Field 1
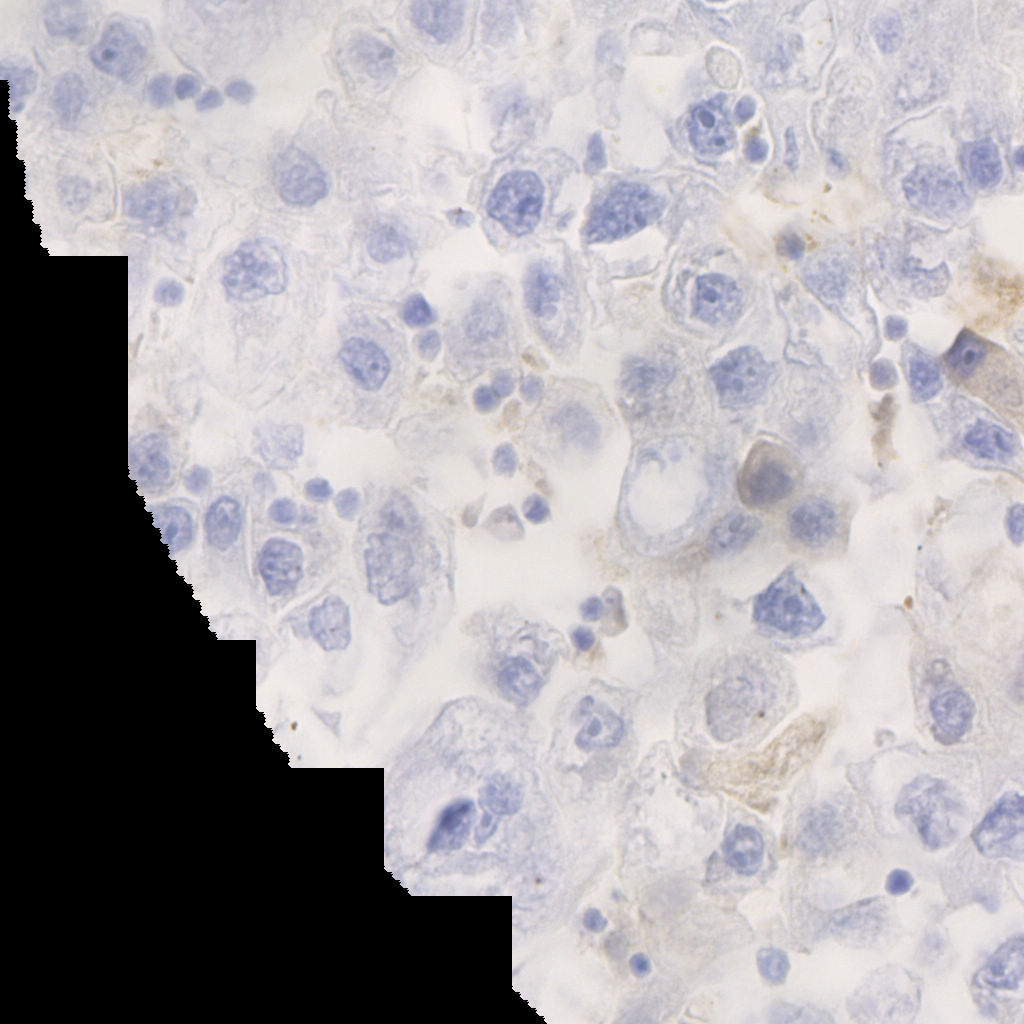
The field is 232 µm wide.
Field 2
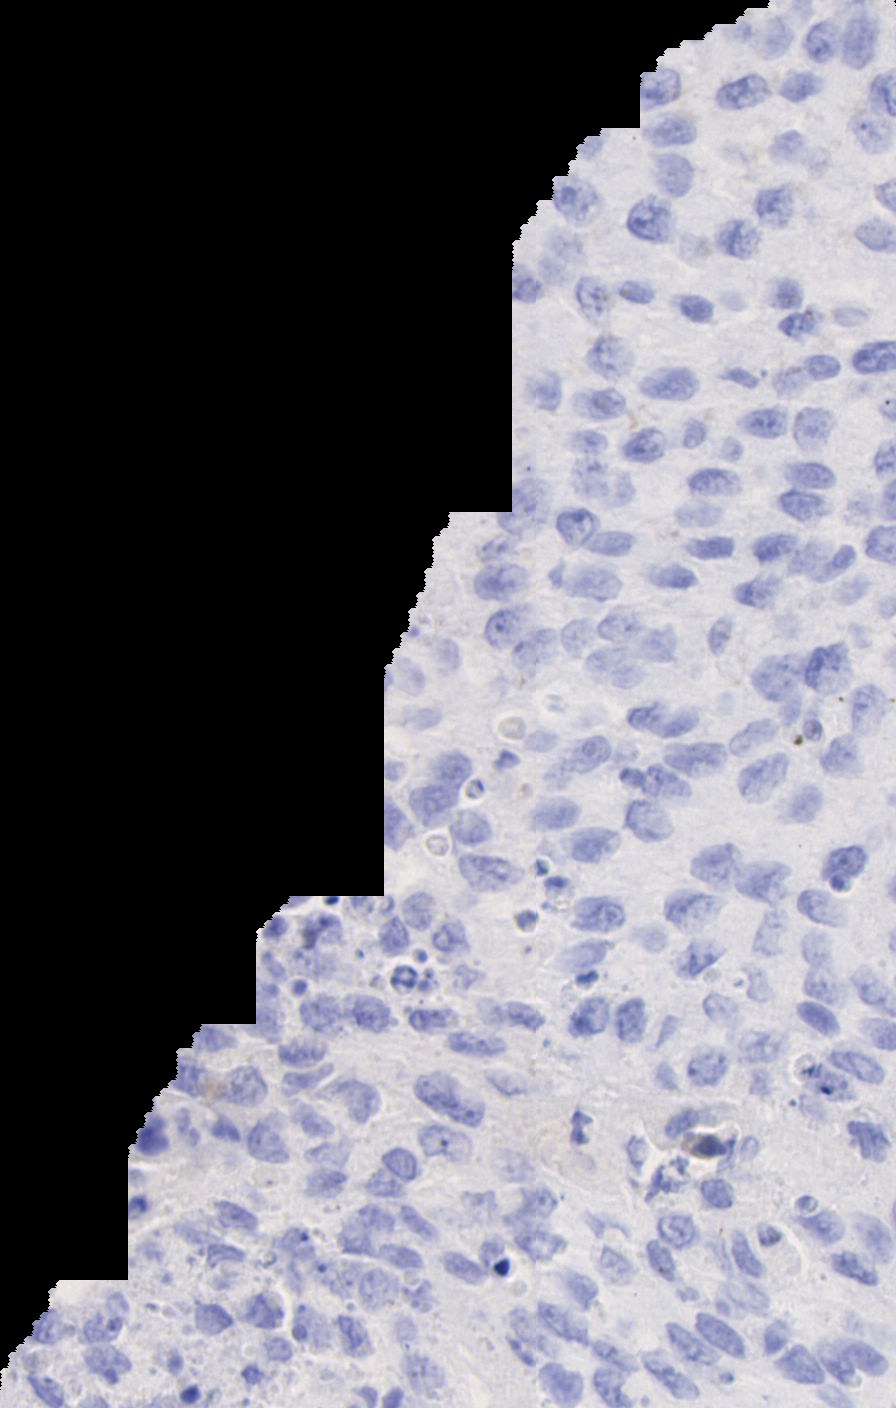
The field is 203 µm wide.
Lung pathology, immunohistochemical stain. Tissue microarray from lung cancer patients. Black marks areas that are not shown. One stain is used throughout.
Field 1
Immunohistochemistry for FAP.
The field consists mainly of tumor tissue.
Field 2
Predominantly tumor tissue.